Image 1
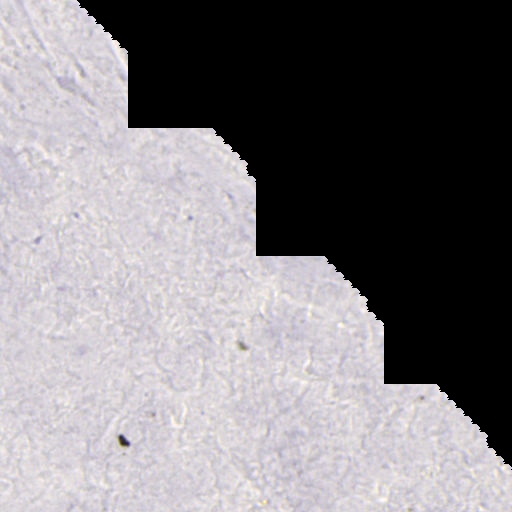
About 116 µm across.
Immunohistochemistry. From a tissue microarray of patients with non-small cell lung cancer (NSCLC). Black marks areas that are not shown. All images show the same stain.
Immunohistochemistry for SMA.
This field shows necrotic tissue.
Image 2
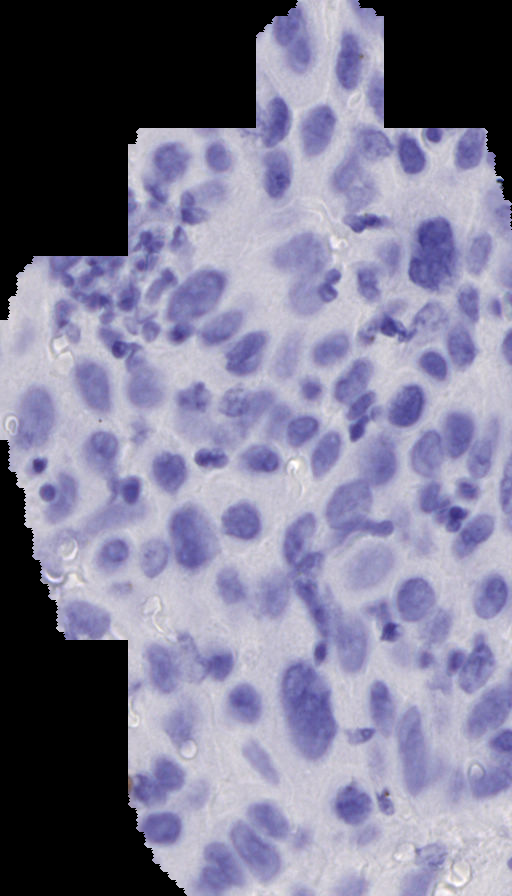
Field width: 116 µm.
Tissue type: tumor.
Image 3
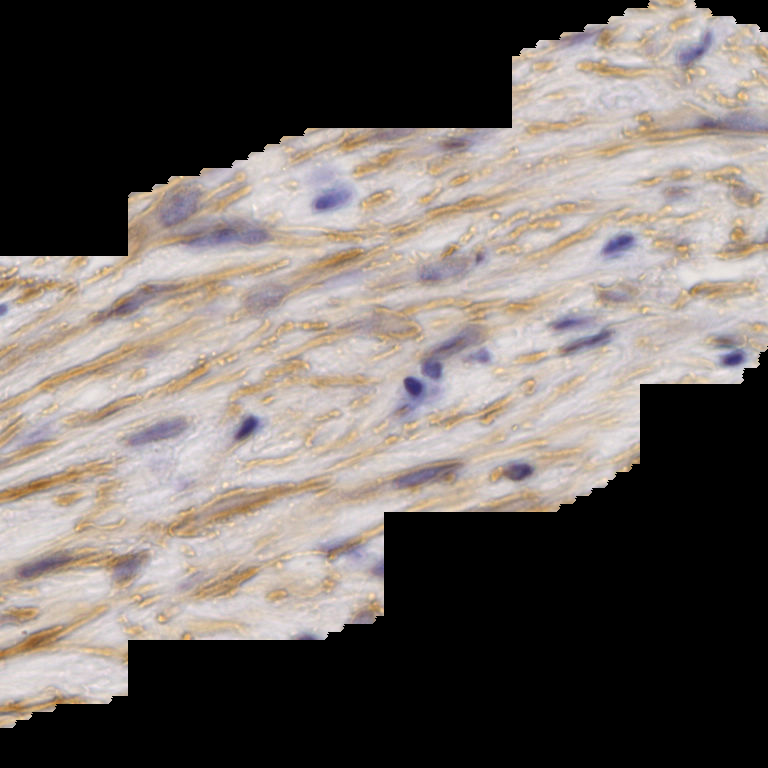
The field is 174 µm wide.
The field consists mainly of stroma.